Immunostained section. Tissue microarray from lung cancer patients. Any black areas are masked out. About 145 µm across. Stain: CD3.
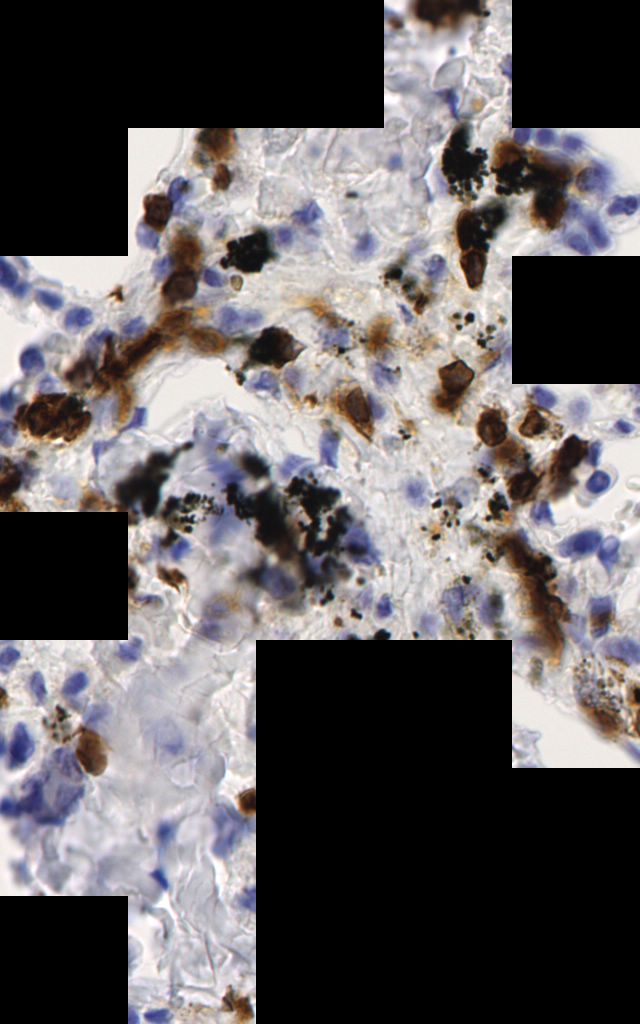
Tissue type: alveolar tissue.